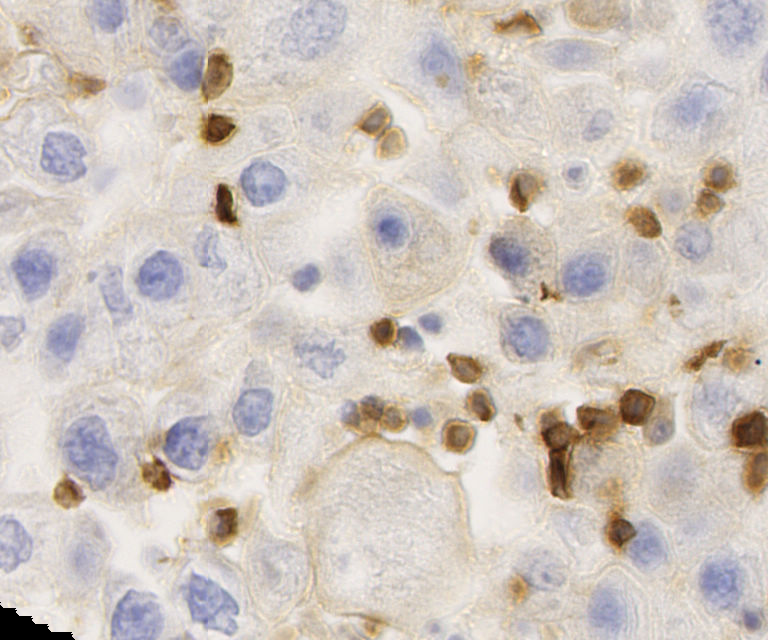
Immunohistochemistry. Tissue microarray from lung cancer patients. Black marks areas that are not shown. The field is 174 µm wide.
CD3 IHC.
{"tissue": "tumor"}